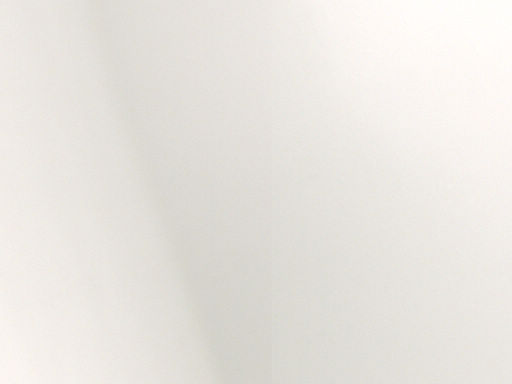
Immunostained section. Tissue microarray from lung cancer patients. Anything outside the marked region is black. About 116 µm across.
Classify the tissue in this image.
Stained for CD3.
Background.